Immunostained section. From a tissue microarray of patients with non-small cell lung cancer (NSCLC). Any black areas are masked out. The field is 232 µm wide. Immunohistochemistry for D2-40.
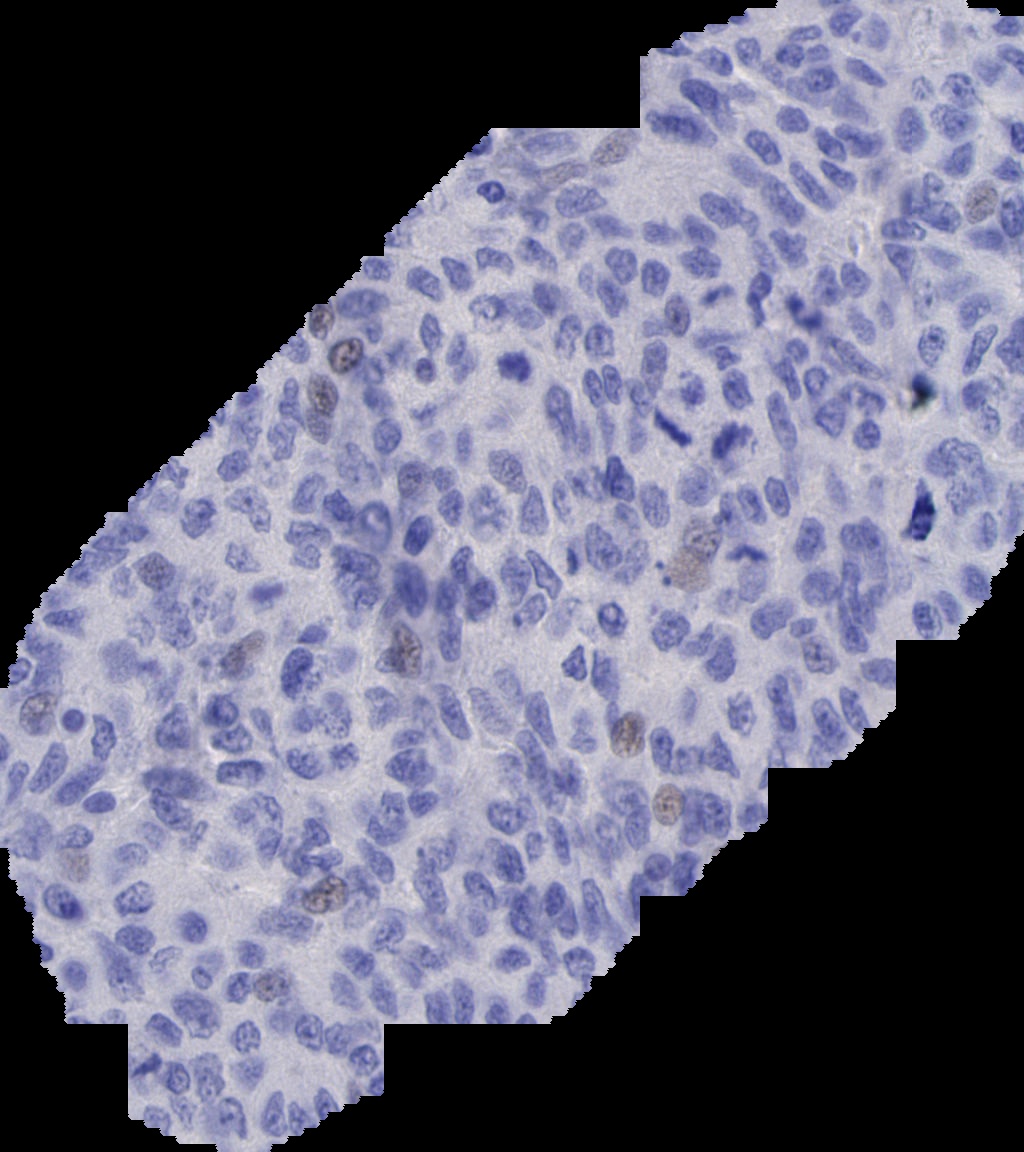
Tissue type: tumor cells.